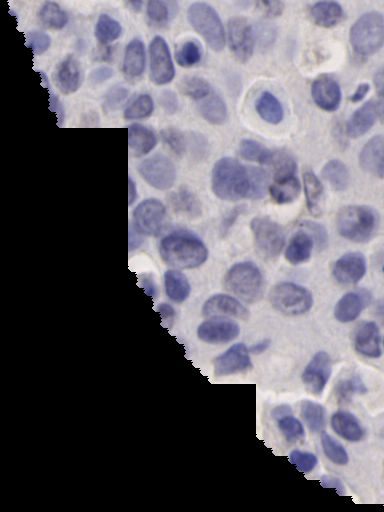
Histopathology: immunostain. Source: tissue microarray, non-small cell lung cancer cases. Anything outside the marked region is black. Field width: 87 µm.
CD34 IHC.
Tumor tissue.